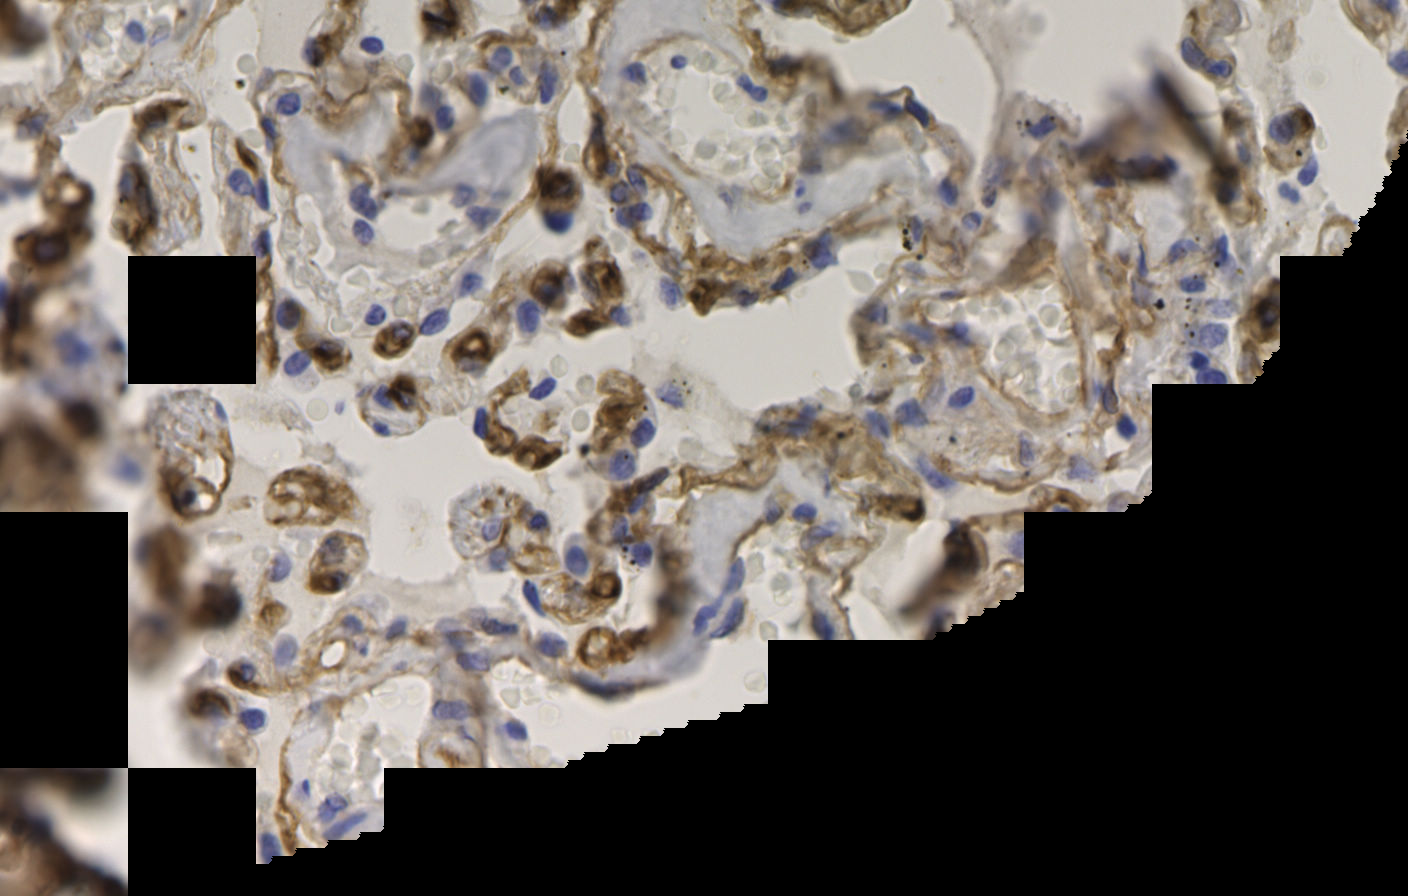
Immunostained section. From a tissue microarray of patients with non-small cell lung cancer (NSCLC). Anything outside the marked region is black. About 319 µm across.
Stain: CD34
Tissue: alveoli